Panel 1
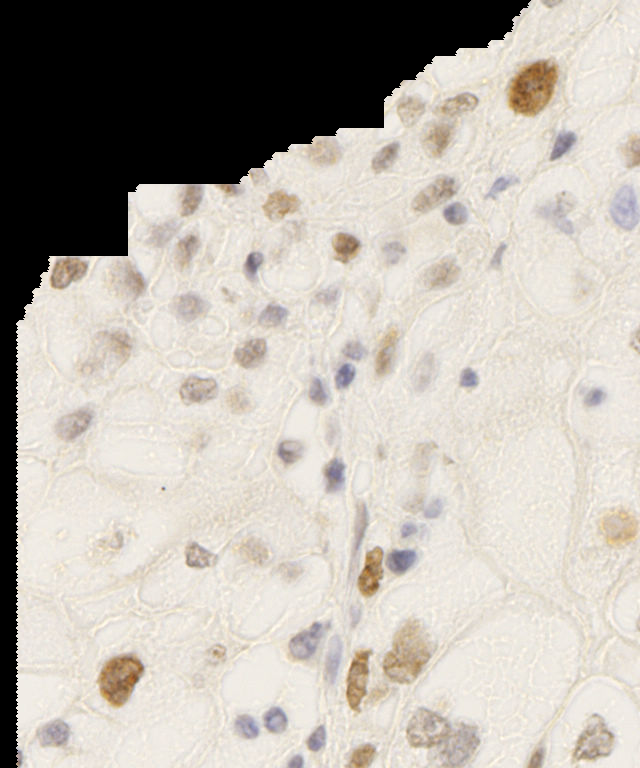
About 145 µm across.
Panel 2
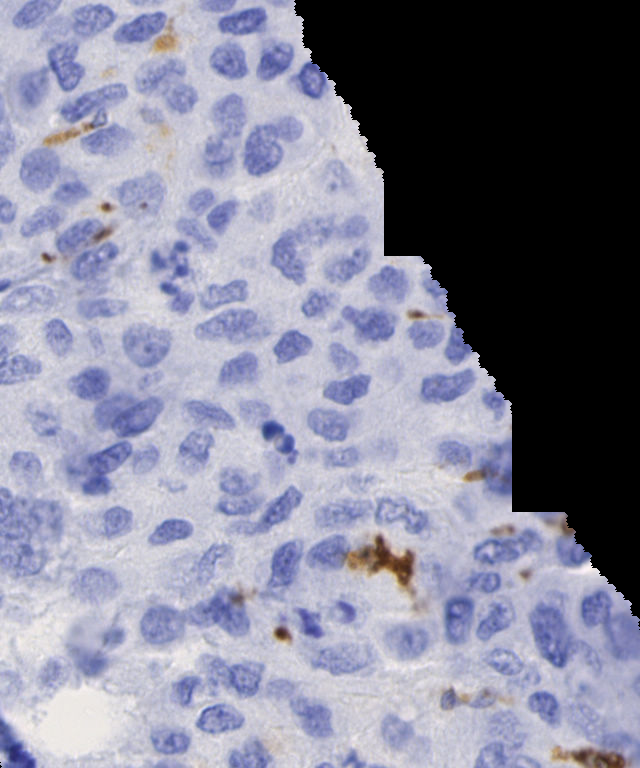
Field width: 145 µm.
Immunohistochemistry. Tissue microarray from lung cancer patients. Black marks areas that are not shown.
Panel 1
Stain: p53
Tissue: tumor
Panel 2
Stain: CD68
Tissue: tumor